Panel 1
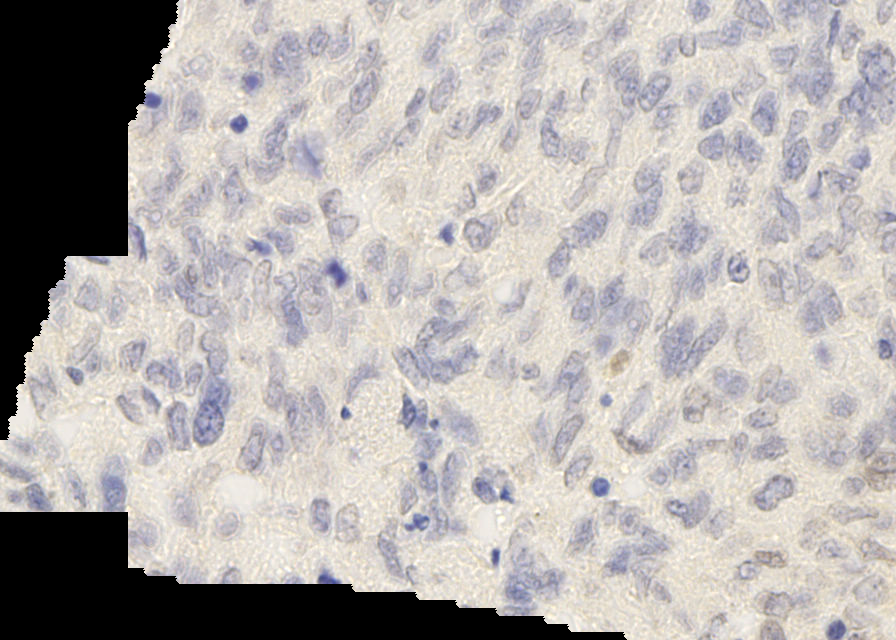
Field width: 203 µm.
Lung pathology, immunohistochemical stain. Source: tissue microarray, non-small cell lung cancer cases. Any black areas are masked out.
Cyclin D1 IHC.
Predominantly tumor.
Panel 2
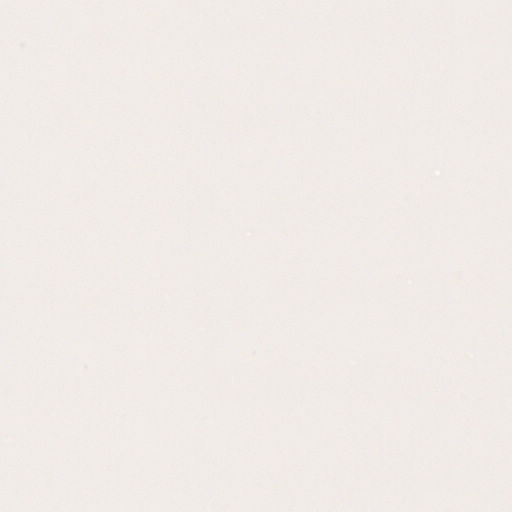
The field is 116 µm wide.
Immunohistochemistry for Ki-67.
Background.
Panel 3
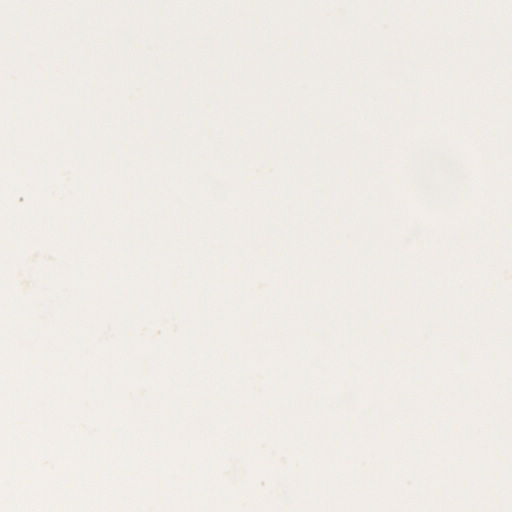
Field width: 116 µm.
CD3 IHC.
Labeled "background".